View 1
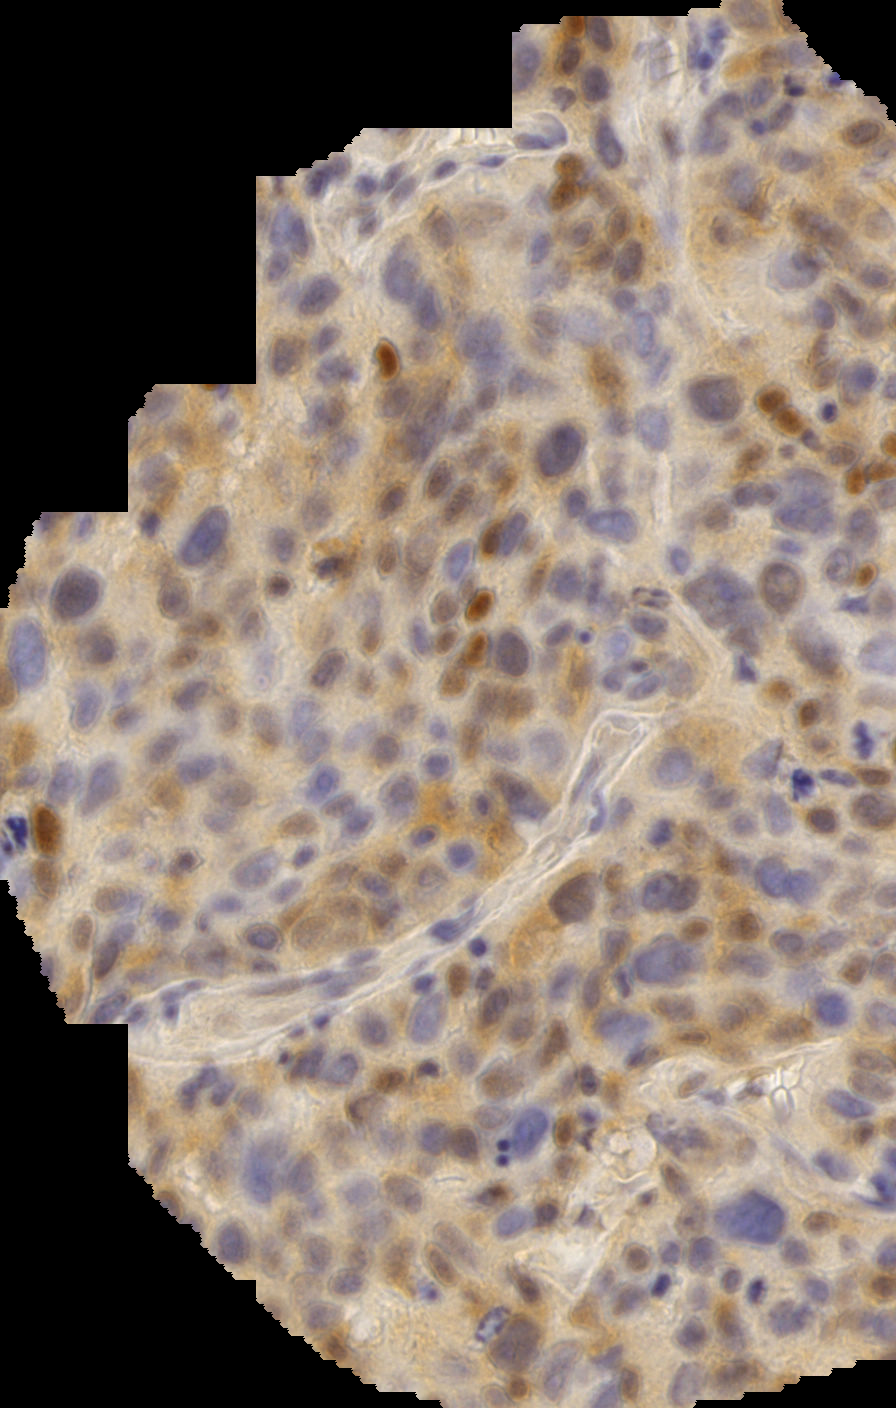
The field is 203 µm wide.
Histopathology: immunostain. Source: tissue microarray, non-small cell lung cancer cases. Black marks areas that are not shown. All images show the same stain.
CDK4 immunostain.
{"tissue": "tumor"}
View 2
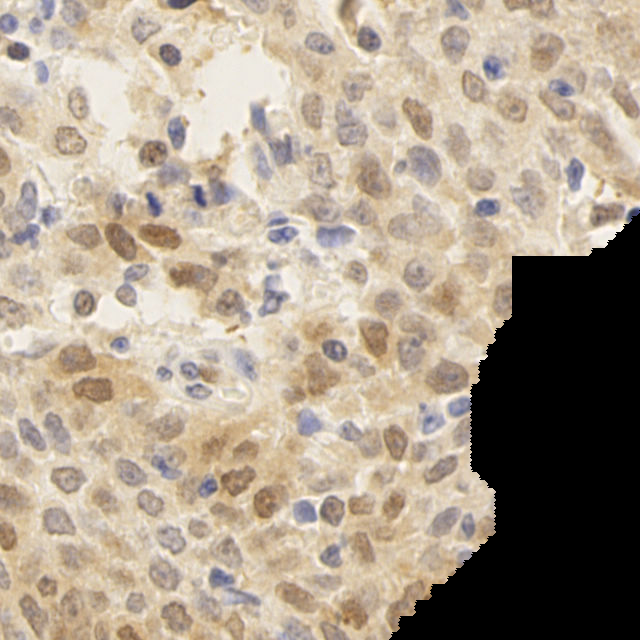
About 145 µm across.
{"tissue": "tumor"}
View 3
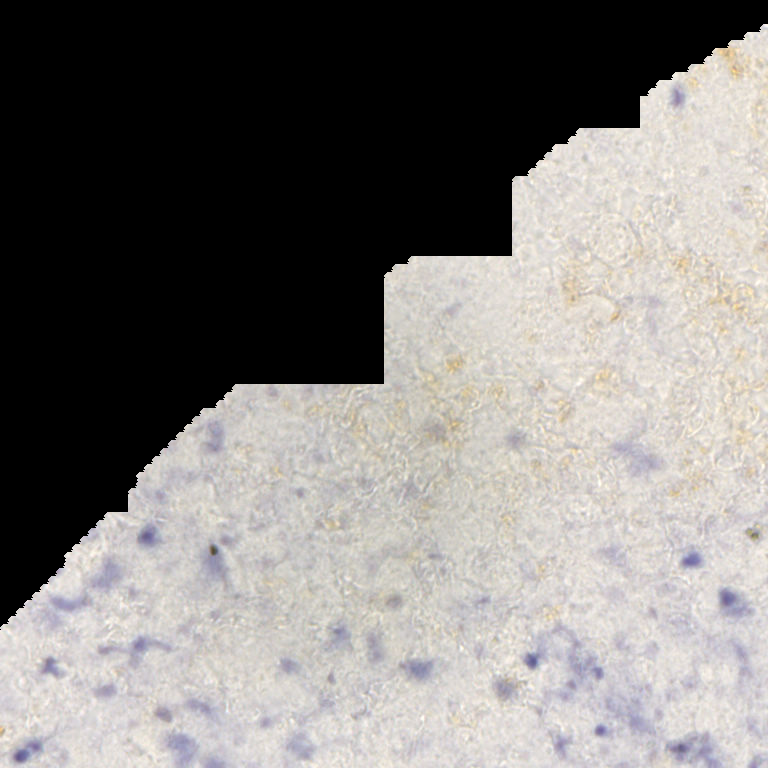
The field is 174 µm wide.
{"tissue": "necrosis"}